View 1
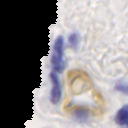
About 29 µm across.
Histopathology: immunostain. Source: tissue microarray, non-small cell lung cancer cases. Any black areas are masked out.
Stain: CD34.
This field shows alveoli.
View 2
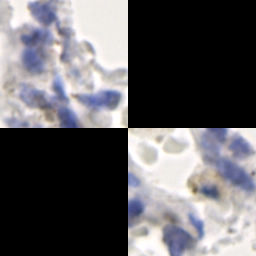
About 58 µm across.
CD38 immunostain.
The field consists mainly of alveoli.